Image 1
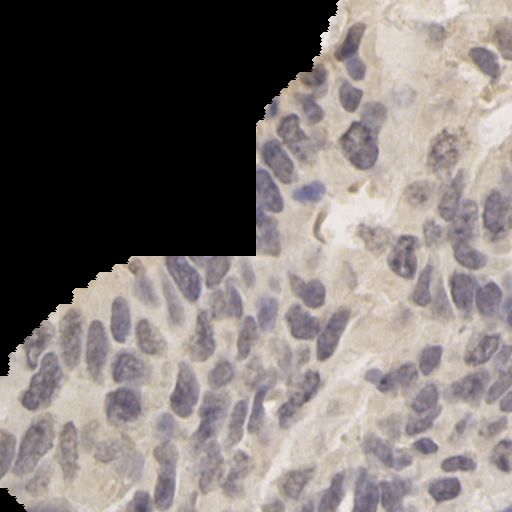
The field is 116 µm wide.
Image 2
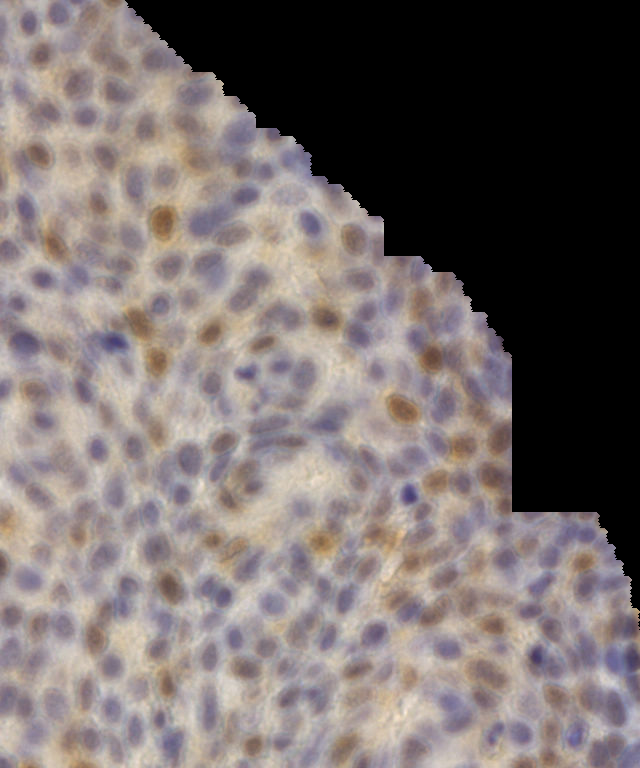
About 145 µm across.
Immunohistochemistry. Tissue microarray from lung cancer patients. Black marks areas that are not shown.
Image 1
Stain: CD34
Tissue: tumor
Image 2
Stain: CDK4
Tissue: tumor